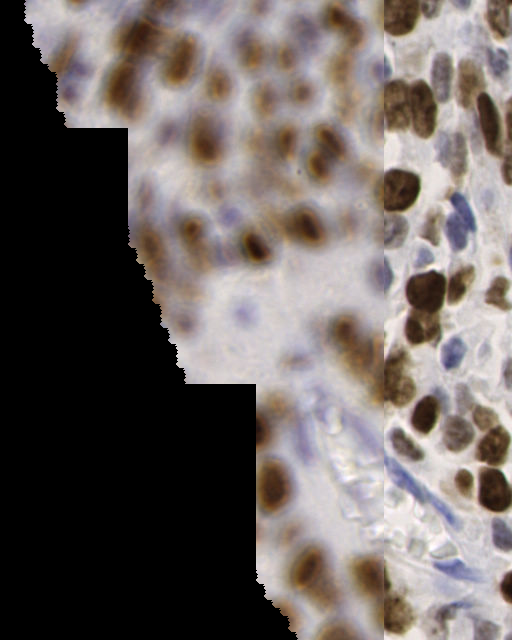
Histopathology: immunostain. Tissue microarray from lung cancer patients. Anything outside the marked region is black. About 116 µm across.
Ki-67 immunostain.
Tumor tissue.